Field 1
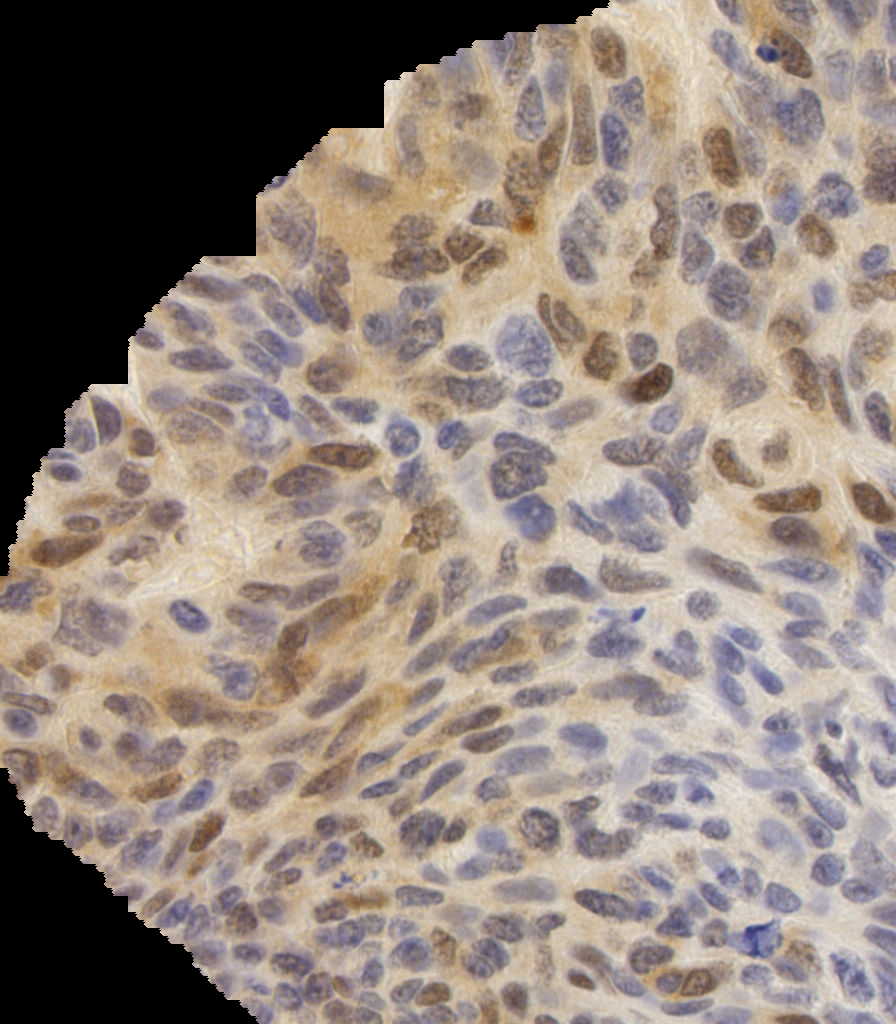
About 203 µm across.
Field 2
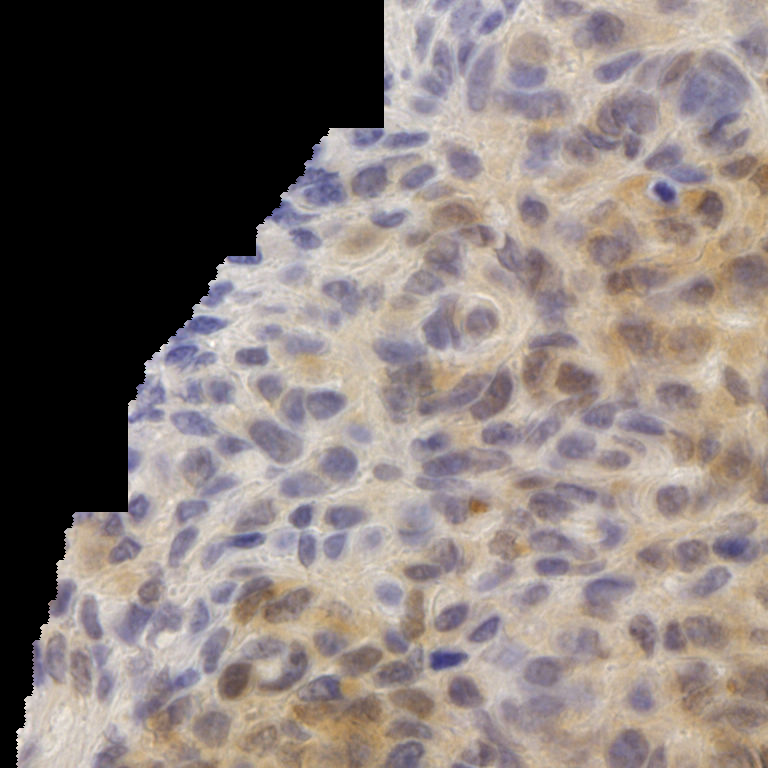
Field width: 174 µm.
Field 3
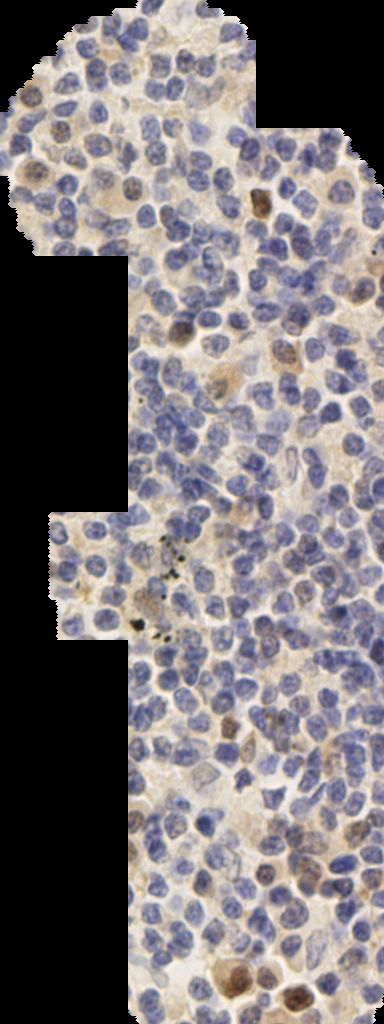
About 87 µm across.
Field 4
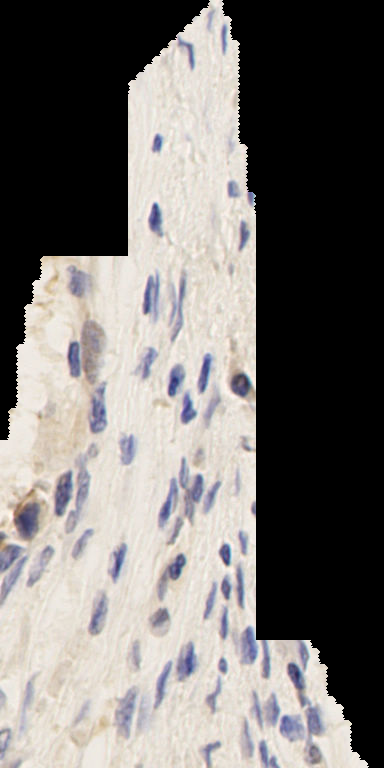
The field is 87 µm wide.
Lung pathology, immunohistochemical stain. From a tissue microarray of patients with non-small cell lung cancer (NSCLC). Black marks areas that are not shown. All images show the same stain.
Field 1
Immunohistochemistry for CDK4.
This field shows tumor cells.
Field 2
Predominantly tumor cells.
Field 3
The field consists mainly of immune cells.
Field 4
This field shows stroma.